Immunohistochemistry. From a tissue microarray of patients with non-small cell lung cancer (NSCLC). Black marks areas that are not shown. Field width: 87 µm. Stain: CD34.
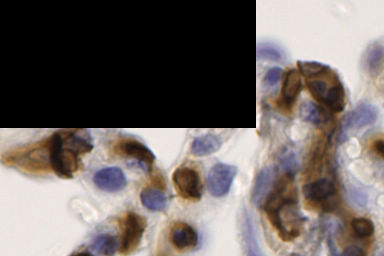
Alveoli.